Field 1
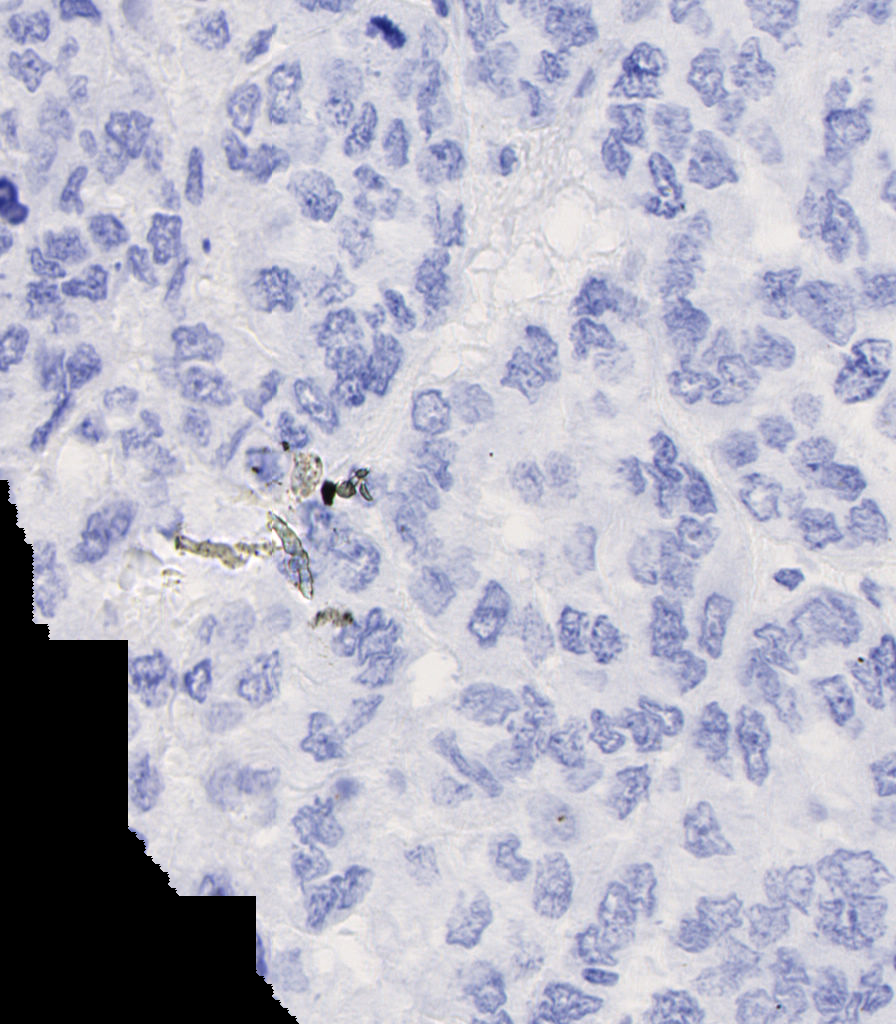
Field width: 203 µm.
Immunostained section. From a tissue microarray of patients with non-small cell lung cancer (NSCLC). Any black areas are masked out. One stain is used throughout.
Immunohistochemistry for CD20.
Tumor.
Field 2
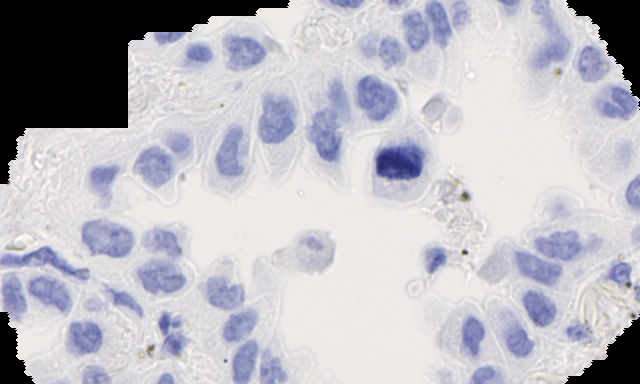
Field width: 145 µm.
This field shows tumor.
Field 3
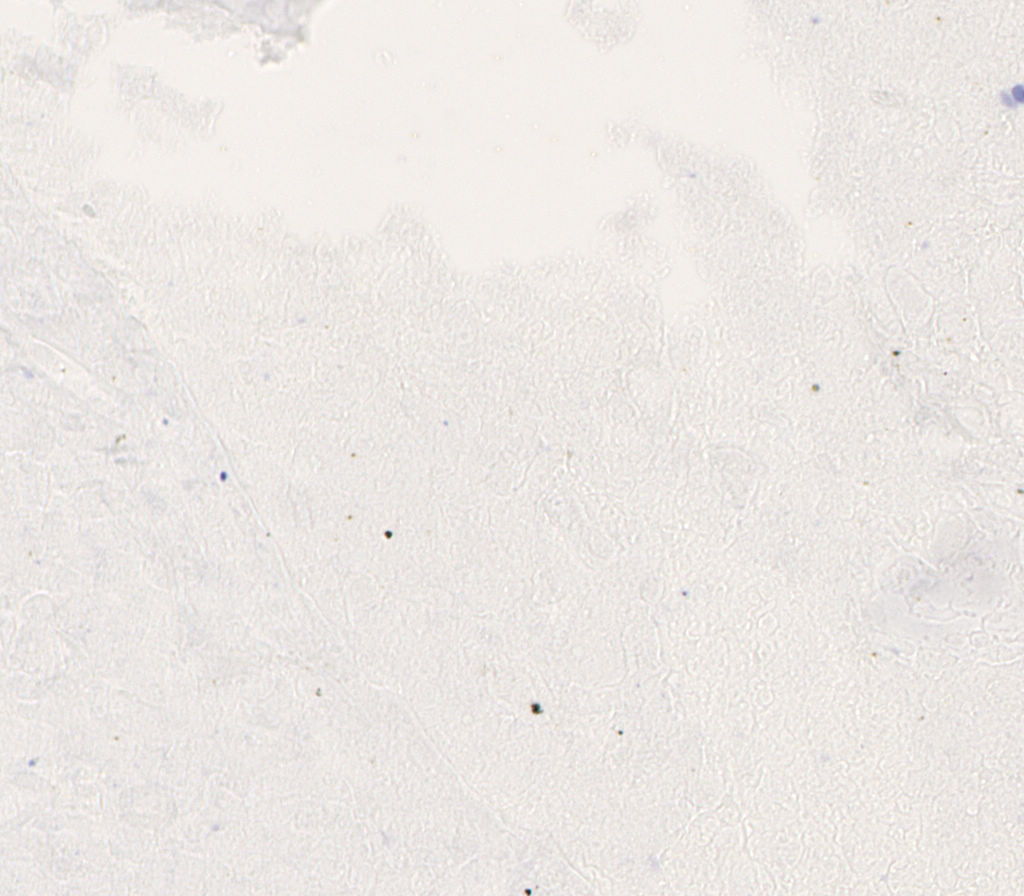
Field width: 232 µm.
The field consists mainly of necrotic tissue.